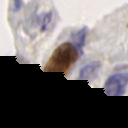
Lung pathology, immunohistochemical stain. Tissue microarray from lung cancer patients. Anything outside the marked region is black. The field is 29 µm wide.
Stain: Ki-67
Tissue: alveoli